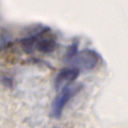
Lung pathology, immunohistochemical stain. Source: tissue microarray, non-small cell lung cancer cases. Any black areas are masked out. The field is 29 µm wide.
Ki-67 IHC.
{"tissue": "alveoli"}